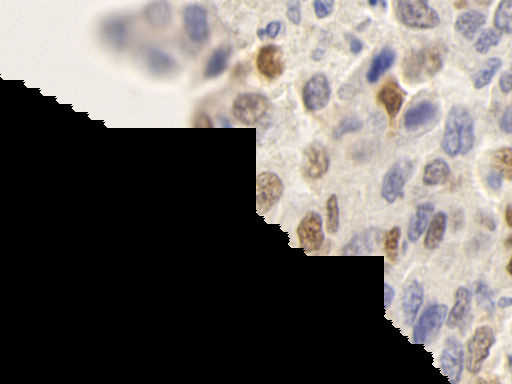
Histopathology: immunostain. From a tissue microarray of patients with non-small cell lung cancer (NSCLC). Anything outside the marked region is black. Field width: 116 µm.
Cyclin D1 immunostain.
The field consists mainly of tumor tissue.